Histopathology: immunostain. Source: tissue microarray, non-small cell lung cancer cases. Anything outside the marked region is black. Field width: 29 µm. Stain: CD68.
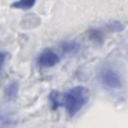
Predominantly alveoli.